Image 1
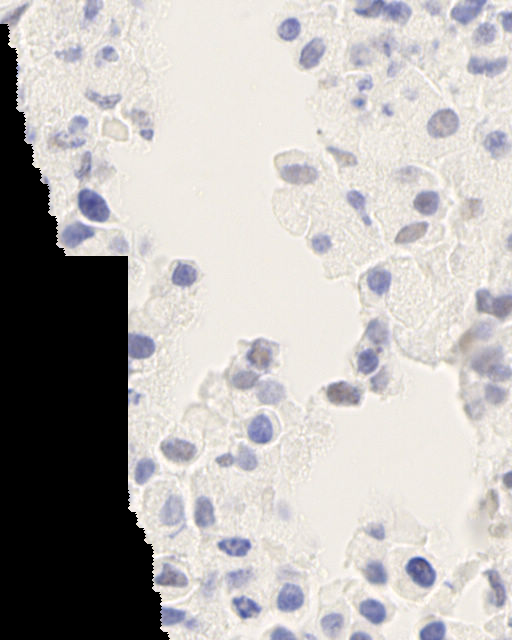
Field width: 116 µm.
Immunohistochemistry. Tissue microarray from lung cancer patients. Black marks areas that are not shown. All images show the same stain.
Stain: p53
Tissue: stroma
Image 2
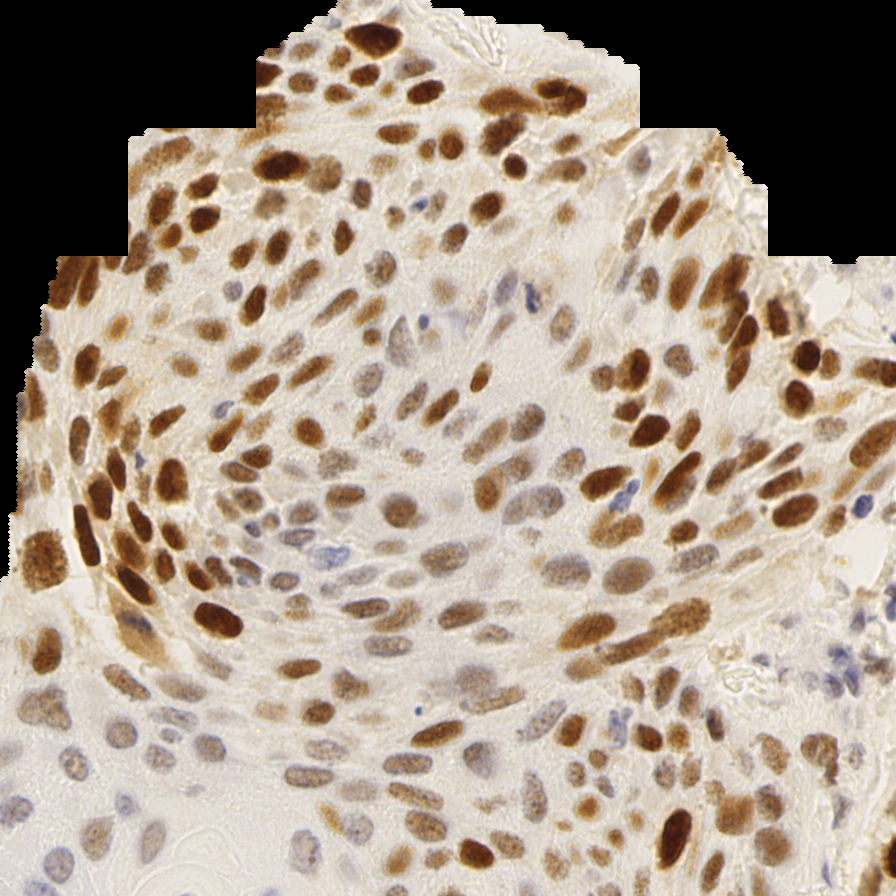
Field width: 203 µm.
Tissue: tumor
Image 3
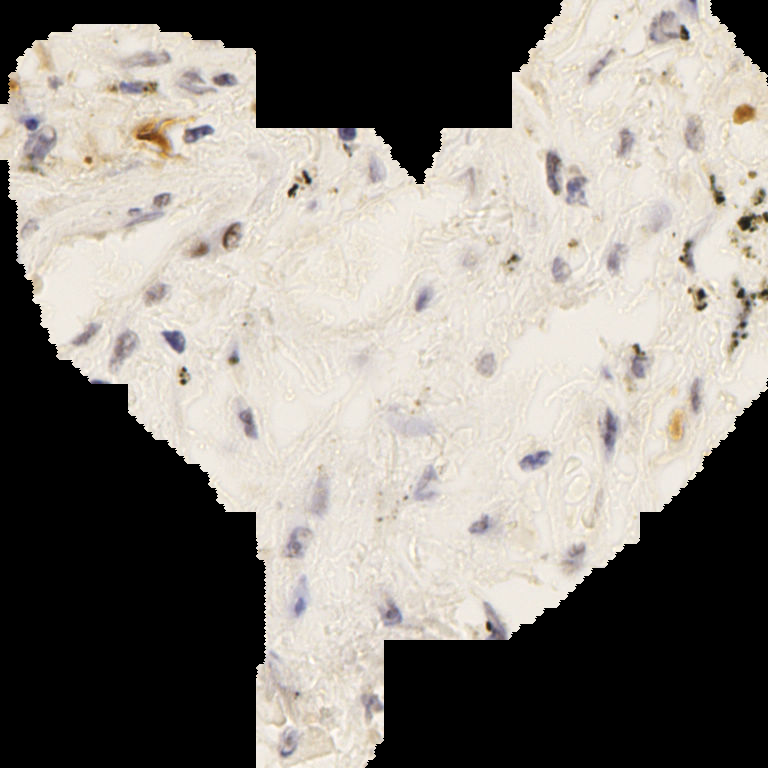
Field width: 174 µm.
Tissue: stroma
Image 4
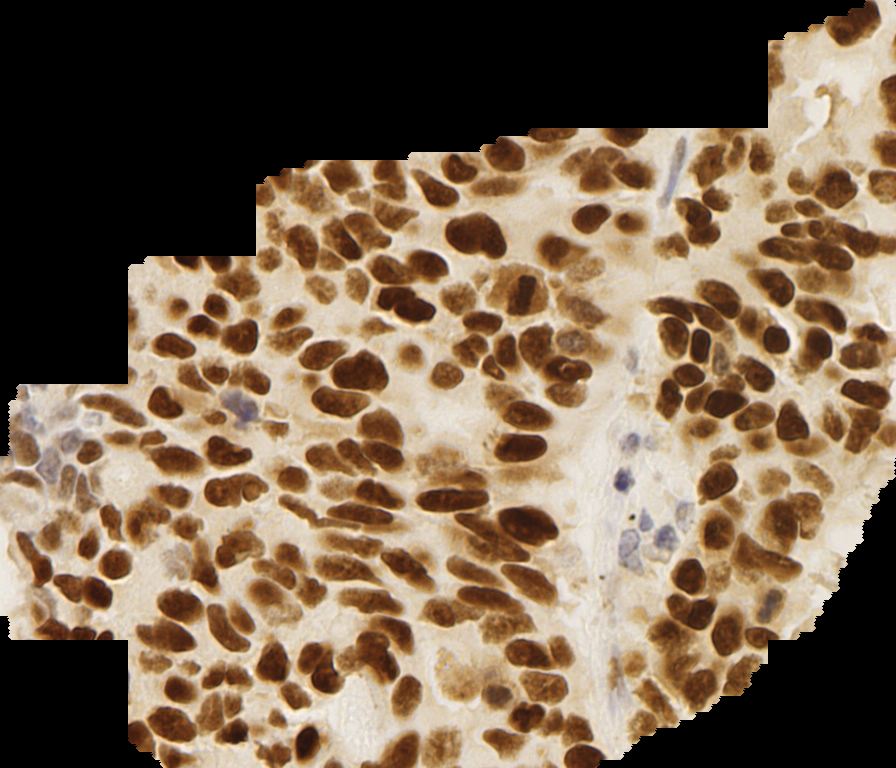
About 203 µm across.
Tissue: tumor
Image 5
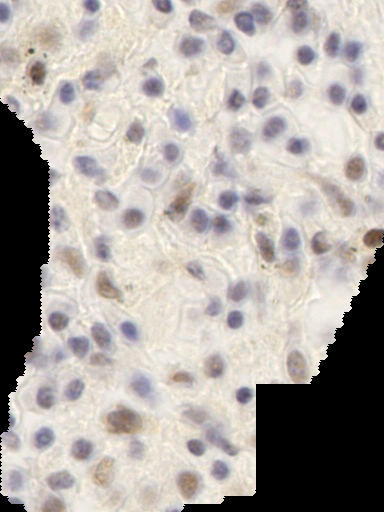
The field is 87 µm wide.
Tissue: immune cells